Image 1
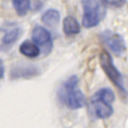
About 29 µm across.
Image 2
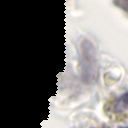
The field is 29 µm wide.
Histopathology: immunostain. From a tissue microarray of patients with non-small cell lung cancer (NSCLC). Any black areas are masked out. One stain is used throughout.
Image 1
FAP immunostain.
Alveolar tissue.
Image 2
The field consists mainly of alveolar tissue.